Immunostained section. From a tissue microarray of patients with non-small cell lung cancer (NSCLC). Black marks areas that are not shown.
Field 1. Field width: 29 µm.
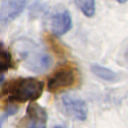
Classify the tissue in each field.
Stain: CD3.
Alveoli.
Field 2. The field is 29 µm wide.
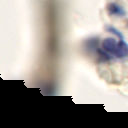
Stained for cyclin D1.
Alveoli.